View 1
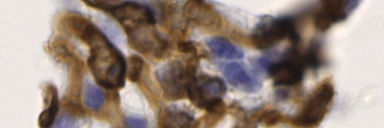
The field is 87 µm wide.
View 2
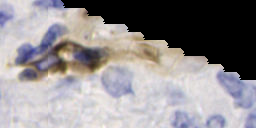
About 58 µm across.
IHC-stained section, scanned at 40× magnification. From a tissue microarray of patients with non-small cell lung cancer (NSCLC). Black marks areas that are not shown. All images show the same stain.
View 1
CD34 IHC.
{"tissue": "alveoli"}
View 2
{"tissue": "alveoli"}